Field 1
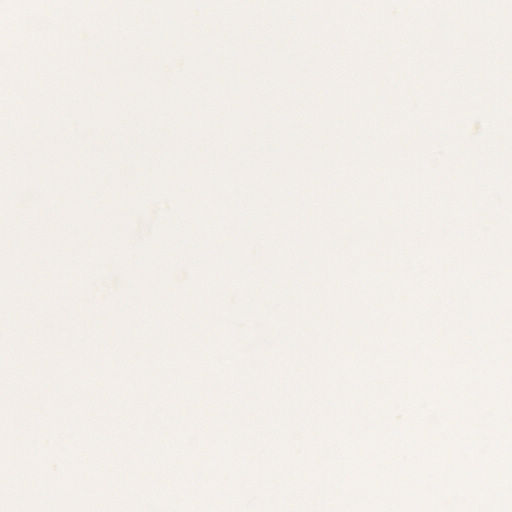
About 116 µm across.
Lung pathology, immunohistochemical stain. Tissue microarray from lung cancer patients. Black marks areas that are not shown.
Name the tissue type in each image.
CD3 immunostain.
Background.
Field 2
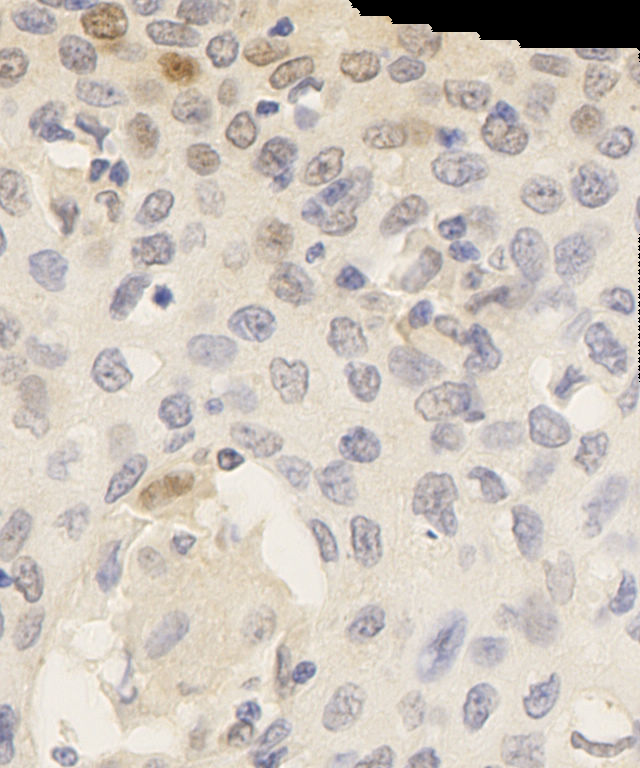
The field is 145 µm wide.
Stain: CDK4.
Tumor tissue.
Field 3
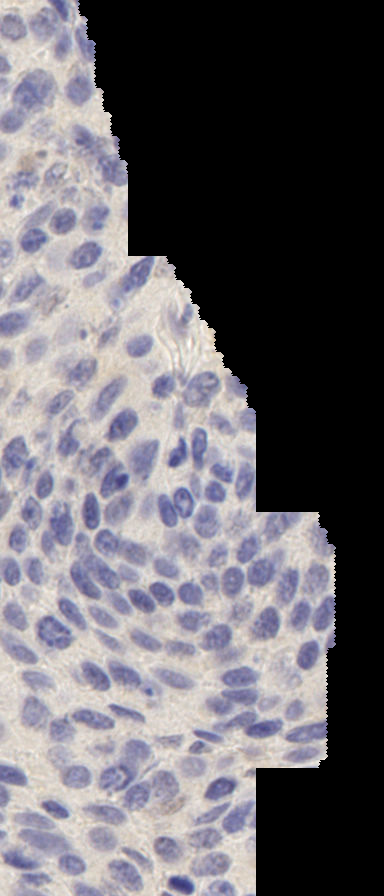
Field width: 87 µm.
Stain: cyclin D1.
Tumor tissue.
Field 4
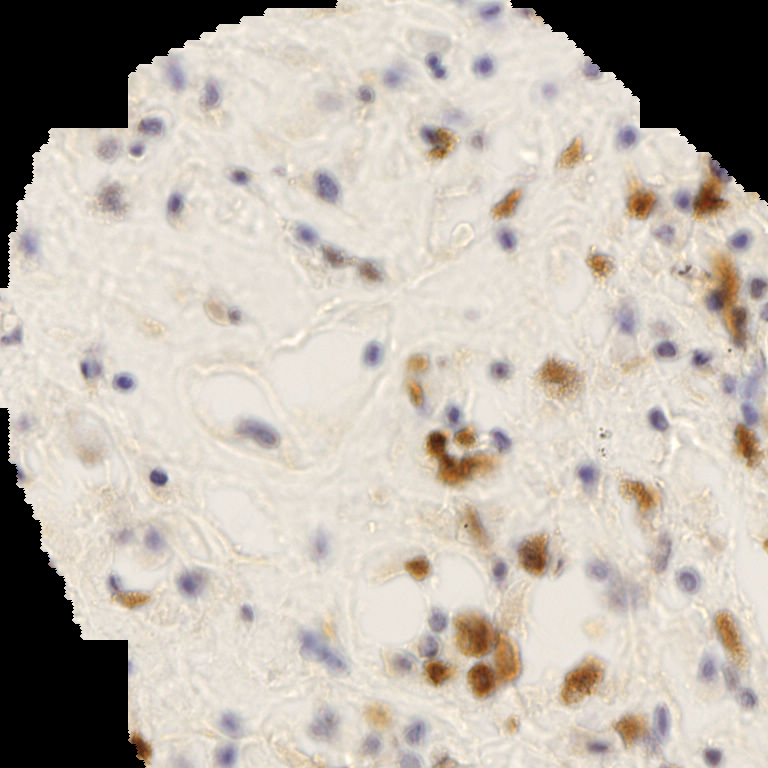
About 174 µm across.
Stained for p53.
Stromal tissue.
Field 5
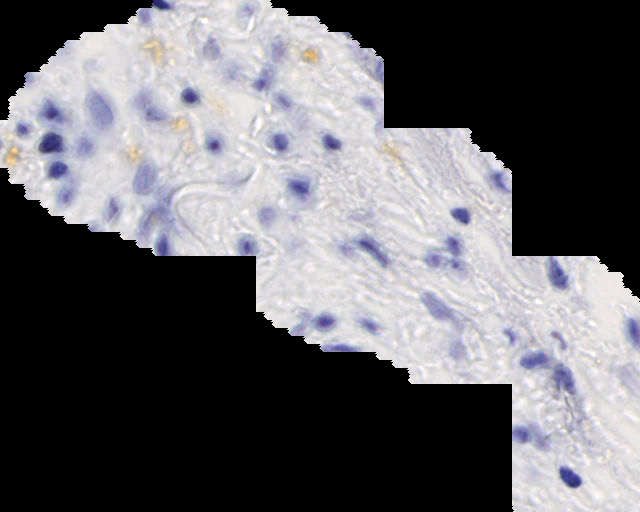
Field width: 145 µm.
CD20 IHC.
Stromal tissue.
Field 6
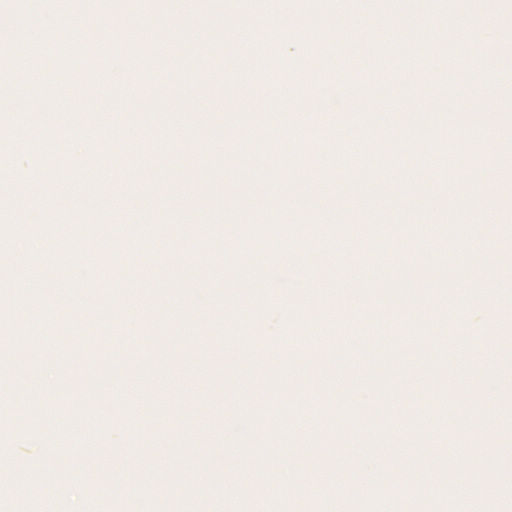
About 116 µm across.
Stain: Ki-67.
Background.